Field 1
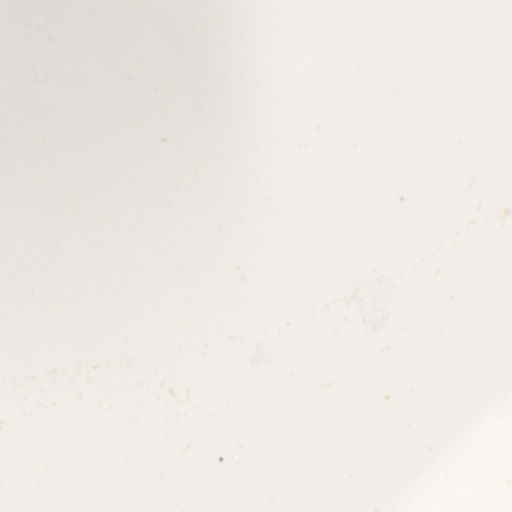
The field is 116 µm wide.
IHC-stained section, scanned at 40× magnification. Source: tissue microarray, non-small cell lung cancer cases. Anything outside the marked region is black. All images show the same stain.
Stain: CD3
Tissue: background
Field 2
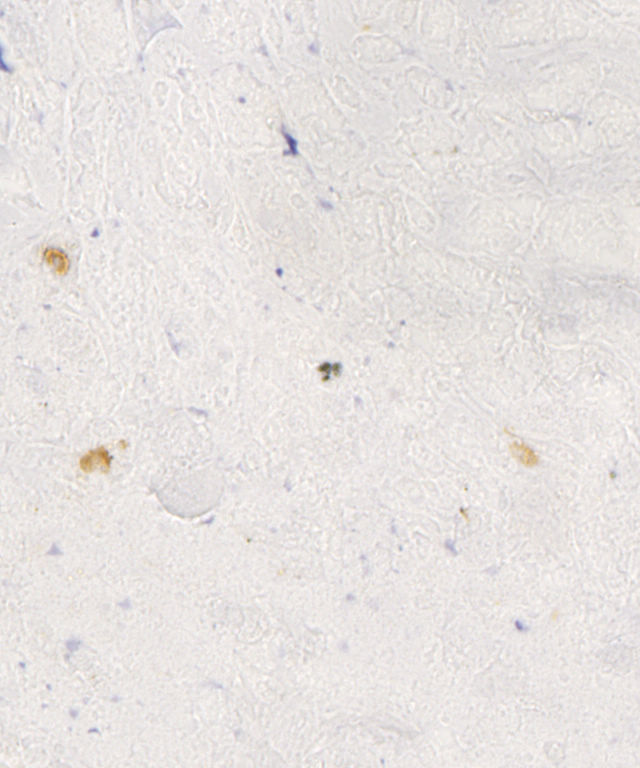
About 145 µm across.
Tissue: necrosis
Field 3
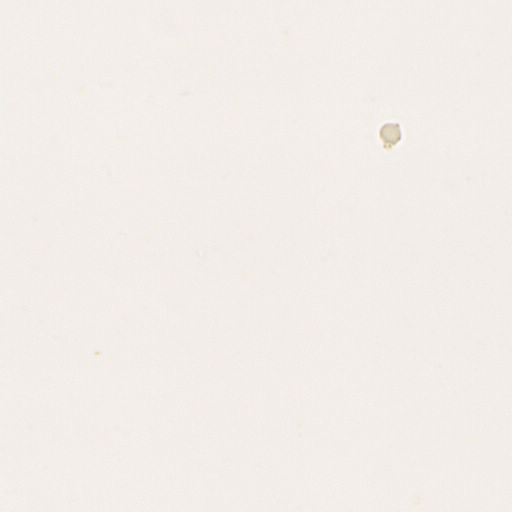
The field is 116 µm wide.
Tissue: background